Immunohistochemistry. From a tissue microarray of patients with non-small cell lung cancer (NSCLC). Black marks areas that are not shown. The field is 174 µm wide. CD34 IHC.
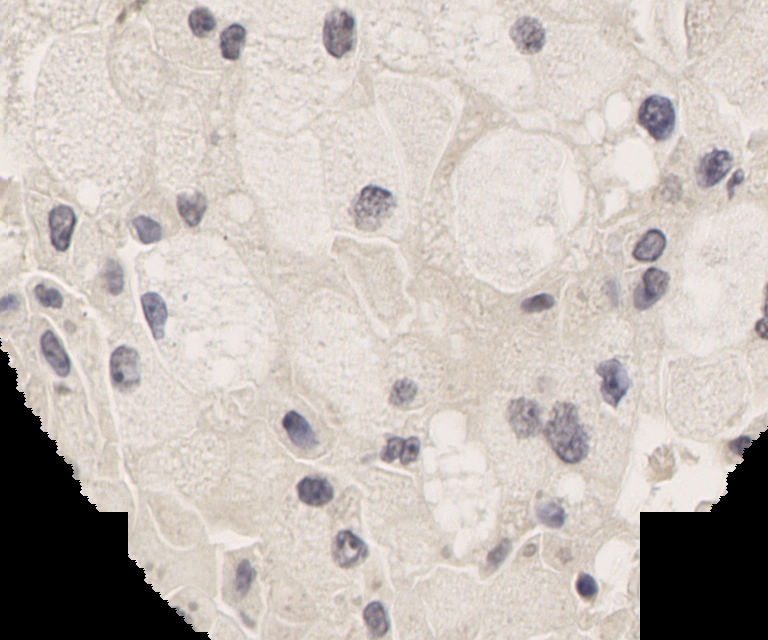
Tissue: tumor